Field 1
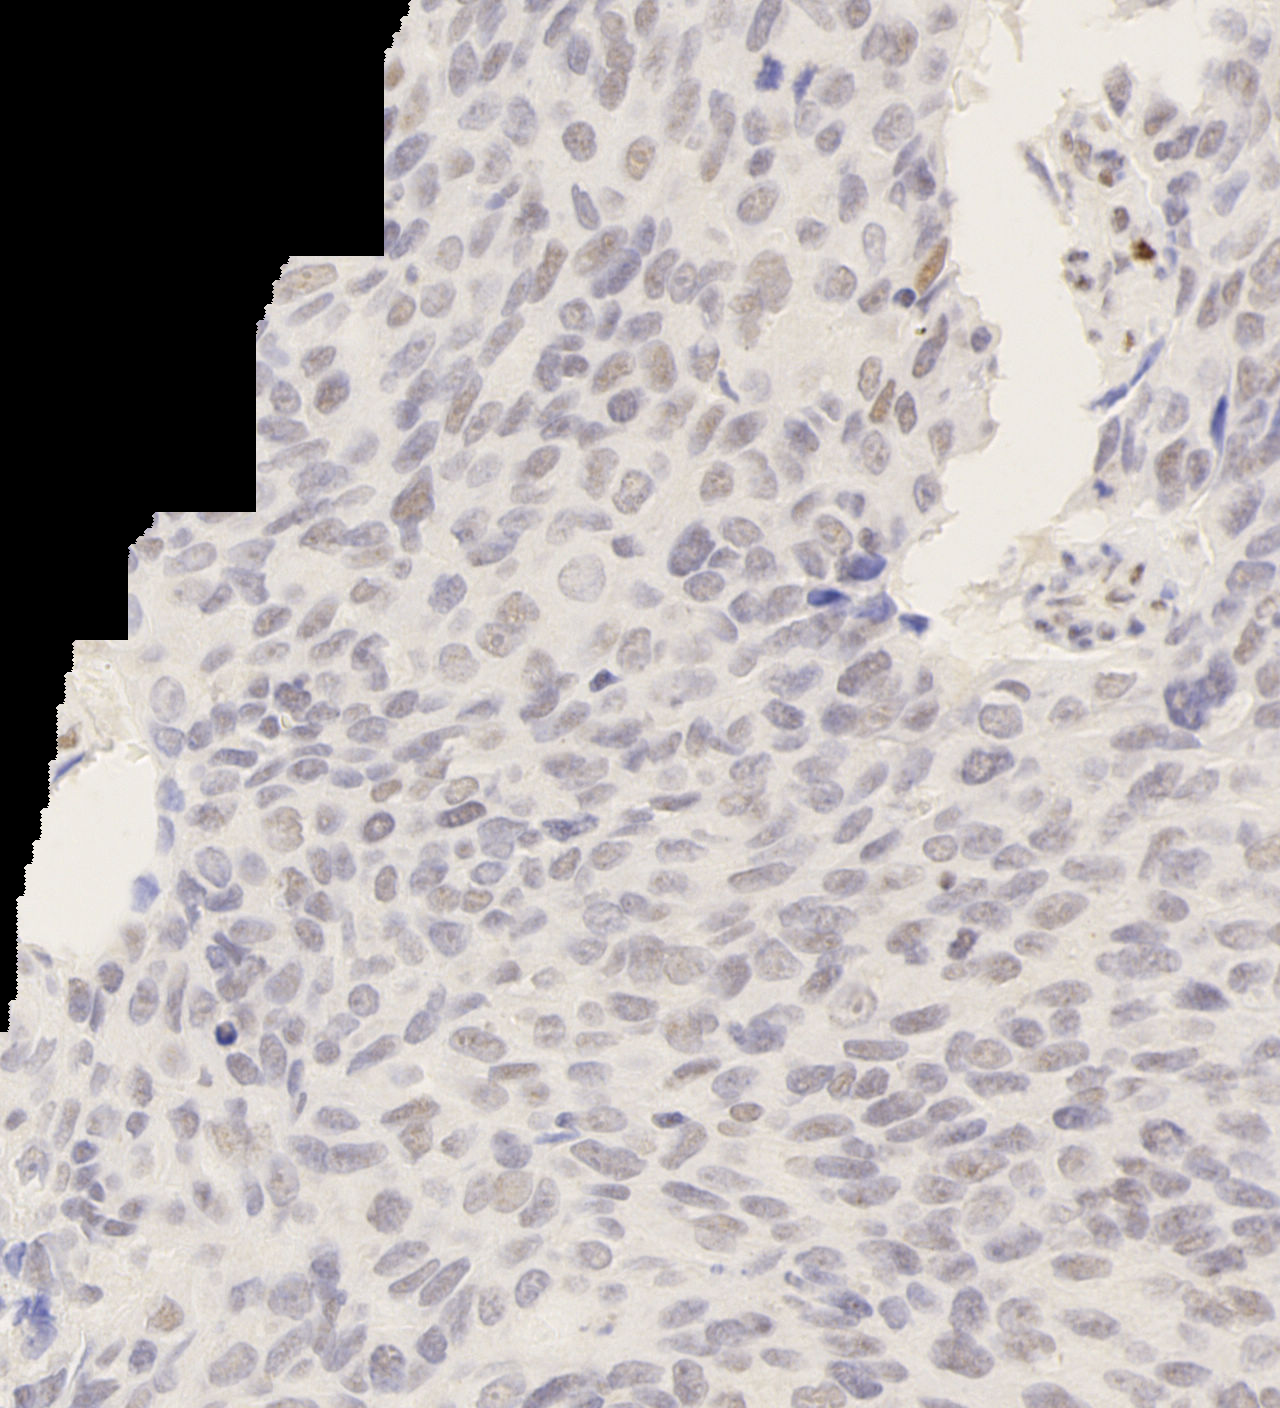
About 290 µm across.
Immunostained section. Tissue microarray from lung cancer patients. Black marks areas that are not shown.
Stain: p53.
{"tissue": "tumor"}
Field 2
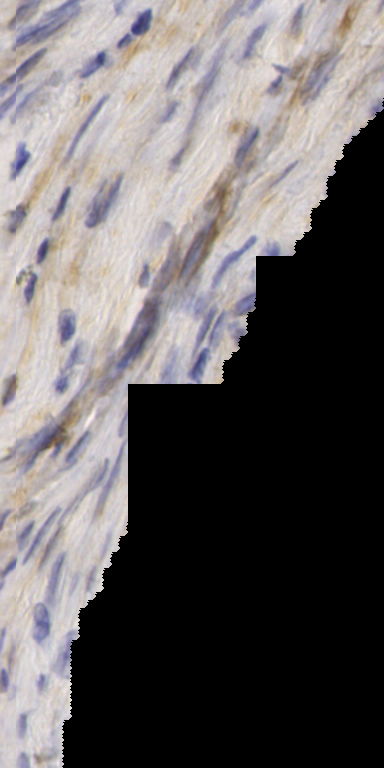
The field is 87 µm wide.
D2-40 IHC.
{"tissue": "stroma"}
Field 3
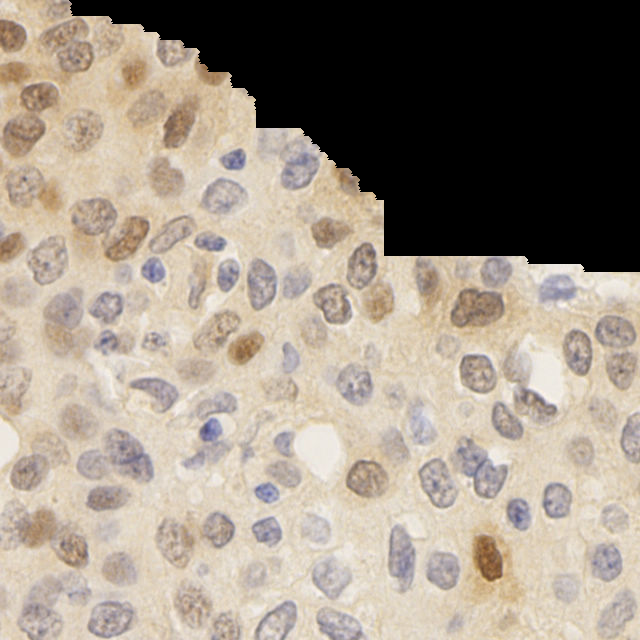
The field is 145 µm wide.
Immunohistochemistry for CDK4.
{"tissue": "tumor"}